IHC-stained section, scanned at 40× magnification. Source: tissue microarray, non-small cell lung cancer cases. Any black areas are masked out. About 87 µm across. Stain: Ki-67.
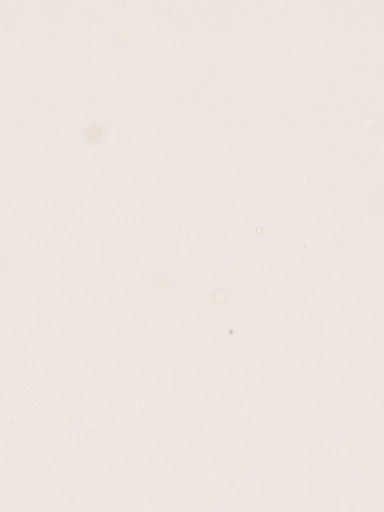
Tissue type: background.